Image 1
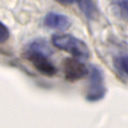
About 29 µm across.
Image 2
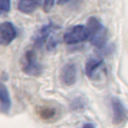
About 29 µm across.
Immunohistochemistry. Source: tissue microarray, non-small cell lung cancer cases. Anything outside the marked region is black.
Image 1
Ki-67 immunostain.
The field consists mainly of alveoli.
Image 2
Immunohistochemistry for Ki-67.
Tissue type: alveoli.